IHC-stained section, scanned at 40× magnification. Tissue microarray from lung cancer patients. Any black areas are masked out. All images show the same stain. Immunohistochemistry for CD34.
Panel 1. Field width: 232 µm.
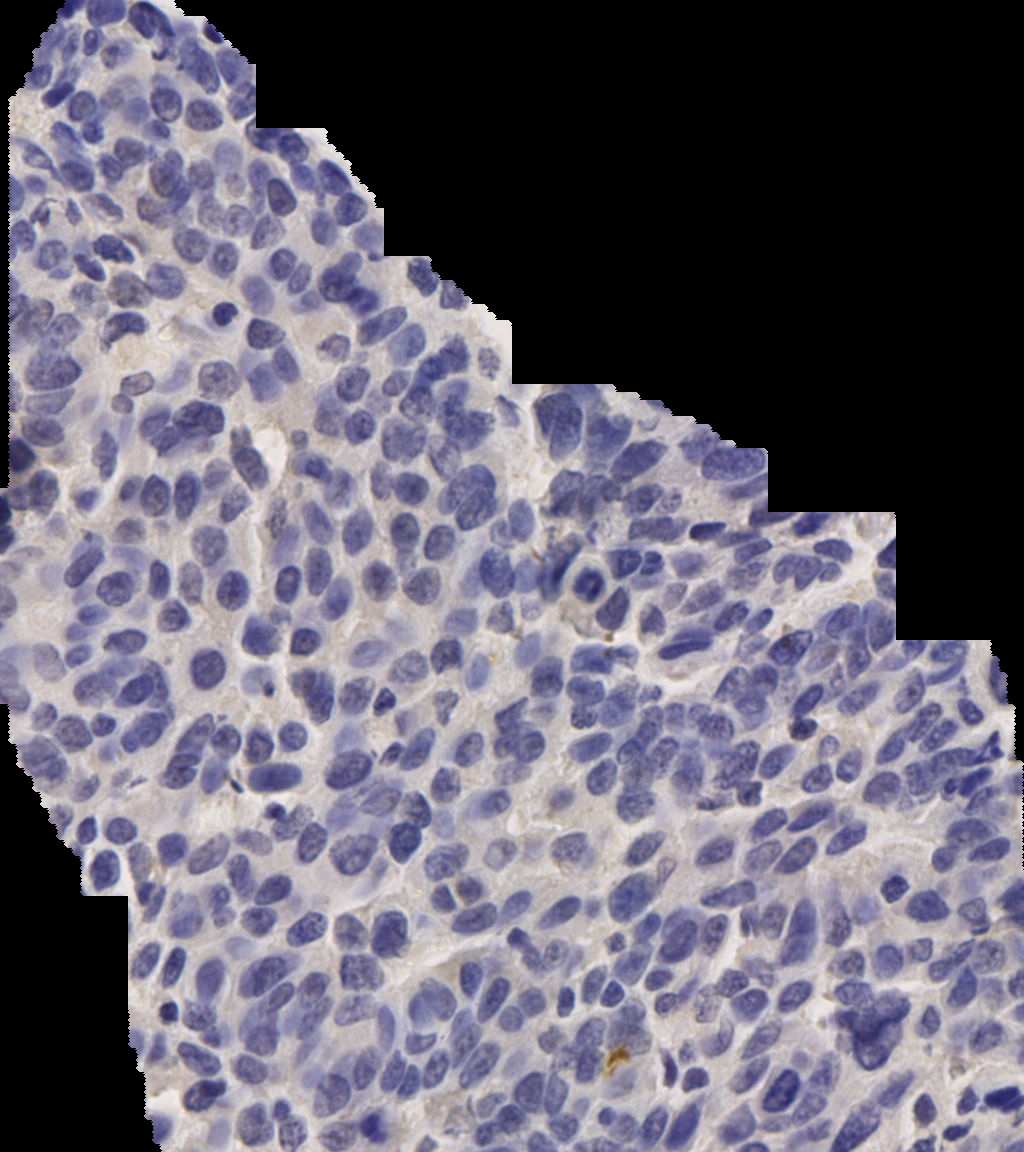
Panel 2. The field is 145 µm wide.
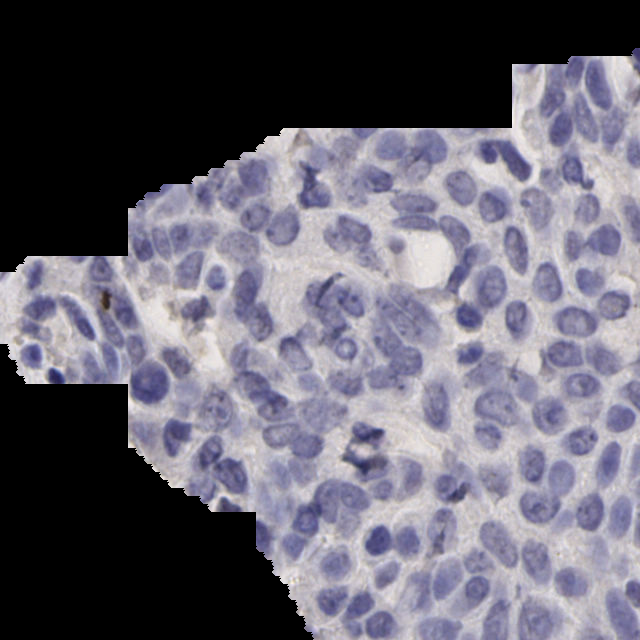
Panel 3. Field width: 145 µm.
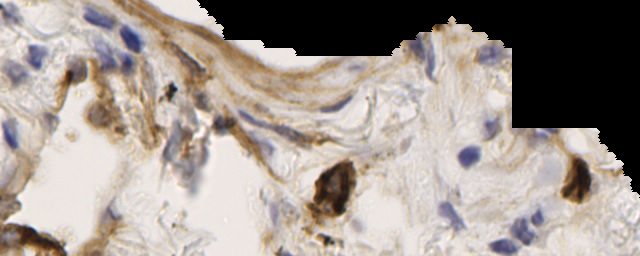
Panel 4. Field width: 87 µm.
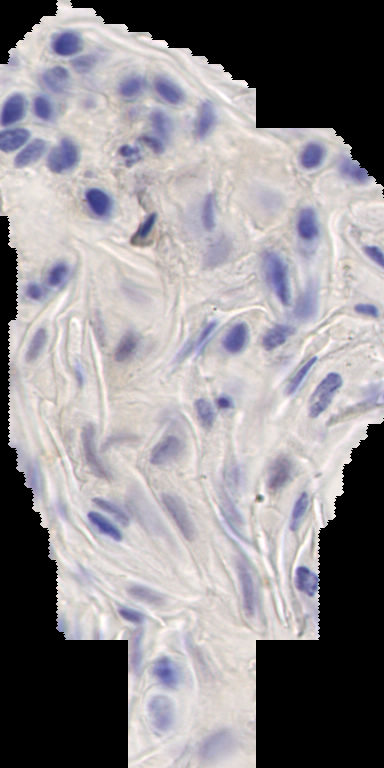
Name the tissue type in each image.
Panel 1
Tumor cells.
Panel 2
Tumor cells.
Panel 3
Stromal tissue.
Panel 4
Stromal tissue.